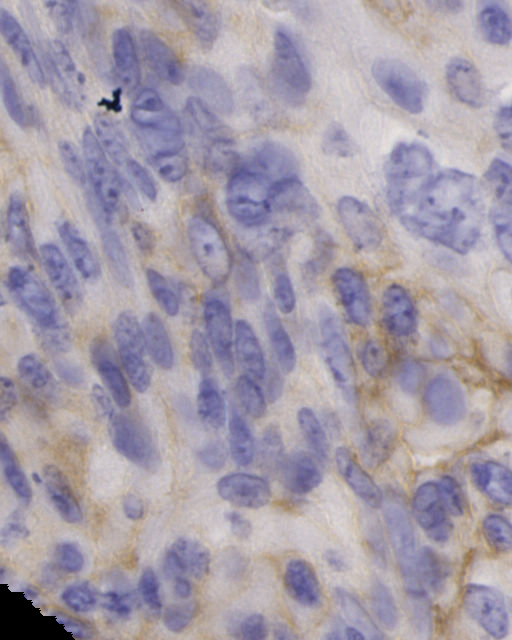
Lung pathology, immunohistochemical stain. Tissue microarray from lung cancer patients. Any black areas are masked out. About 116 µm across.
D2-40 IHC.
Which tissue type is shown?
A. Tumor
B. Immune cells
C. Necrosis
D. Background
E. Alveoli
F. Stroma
A. Tumor